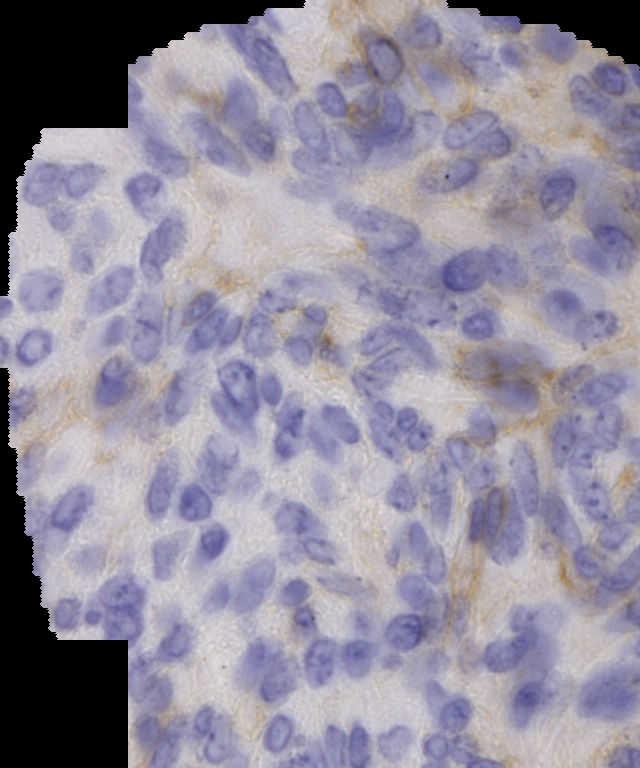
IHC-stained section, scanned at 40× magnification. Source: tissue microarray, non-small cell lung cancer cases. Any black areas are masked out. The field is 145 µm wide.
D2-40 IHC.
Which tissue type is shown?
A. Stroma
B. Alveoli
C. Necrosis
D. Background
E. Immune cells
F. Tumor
F. Tumor